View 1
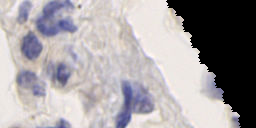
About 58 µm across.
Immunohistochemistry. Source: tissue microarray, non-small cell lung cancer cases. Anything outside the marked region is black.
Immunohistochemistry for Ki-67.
Alveolar tissue.
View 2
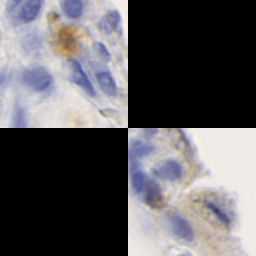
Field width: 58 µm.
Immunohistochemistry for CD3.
Alveolar tissue.